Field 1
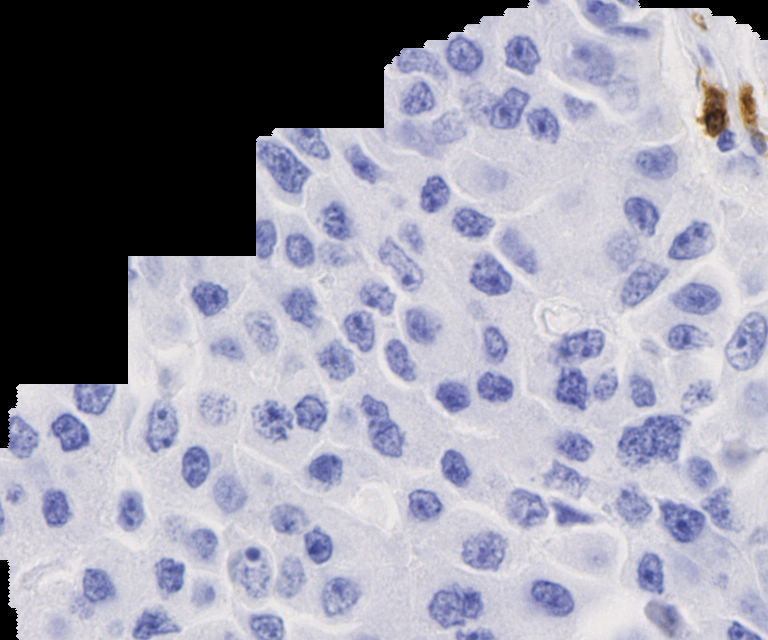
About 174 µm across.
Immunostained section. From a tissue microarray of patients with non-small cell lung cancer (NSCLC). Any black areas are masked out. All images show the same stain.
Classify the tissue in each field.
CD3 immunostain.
Tumor tissue.
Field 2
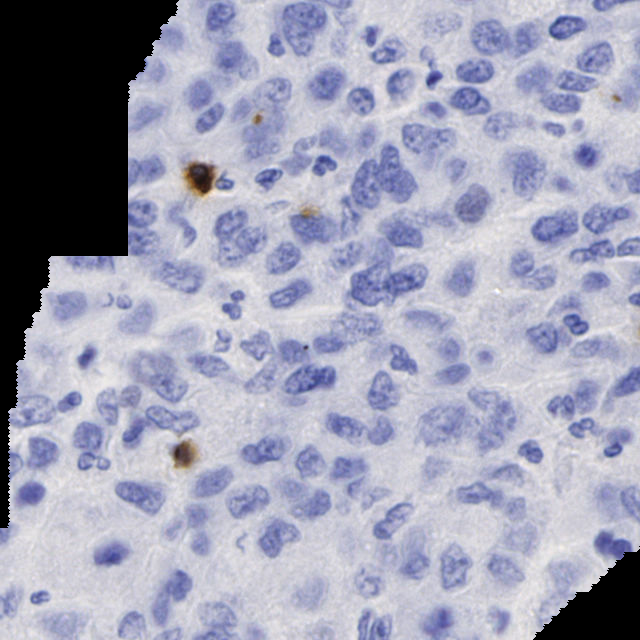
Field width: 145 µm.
Tumor tissue.